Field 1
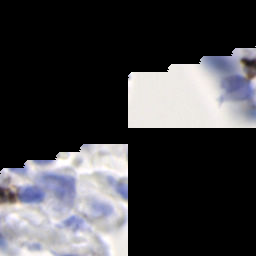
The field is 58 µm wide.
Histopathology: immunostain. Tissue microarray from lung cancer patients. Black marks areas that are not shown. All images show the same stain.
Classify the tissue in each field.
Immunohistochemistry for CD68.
Alveoli.
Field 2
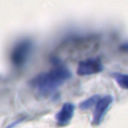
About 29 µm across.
Alveoli.
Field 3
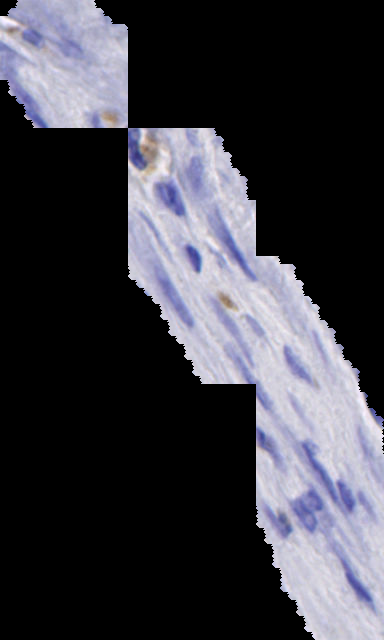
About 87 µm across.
Stroma.